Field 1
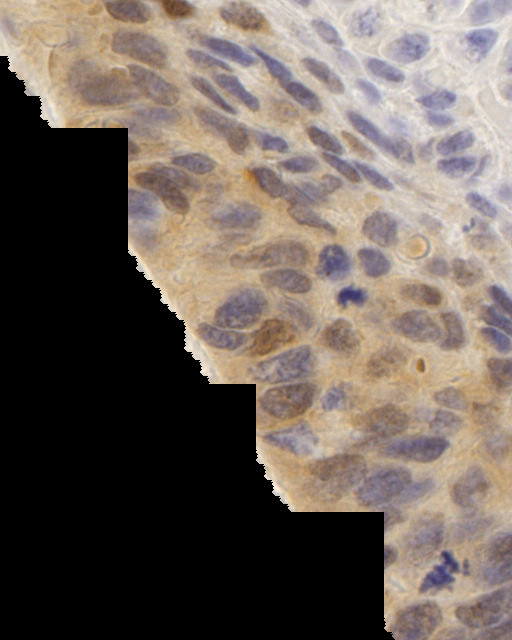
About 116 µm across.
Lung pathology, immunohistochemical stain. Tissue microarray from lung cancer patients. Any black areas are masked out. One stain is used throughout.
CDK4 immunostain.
This field shows tumor tissue.
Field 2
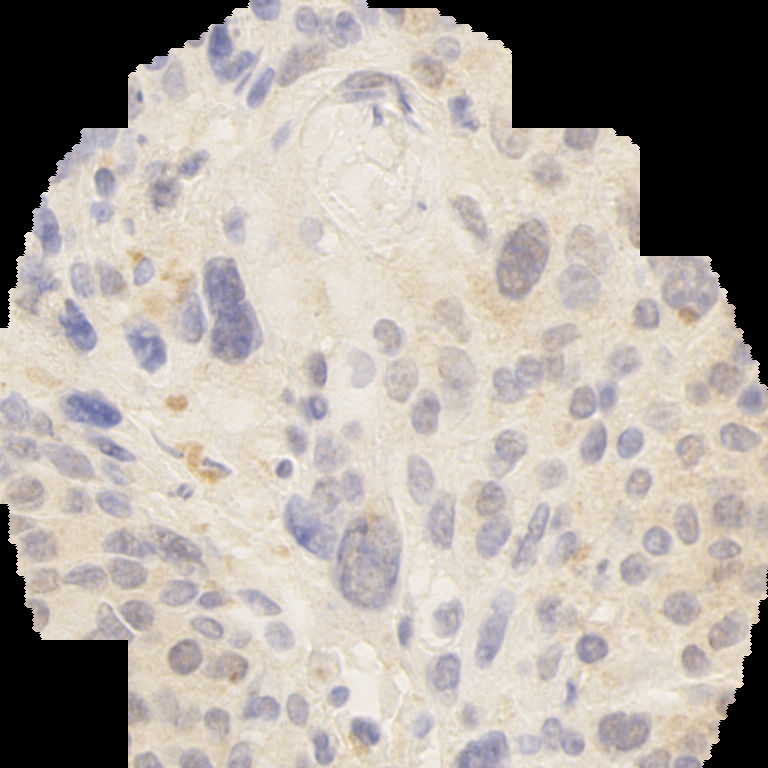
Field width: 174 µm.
Predominantly tumor tissue.